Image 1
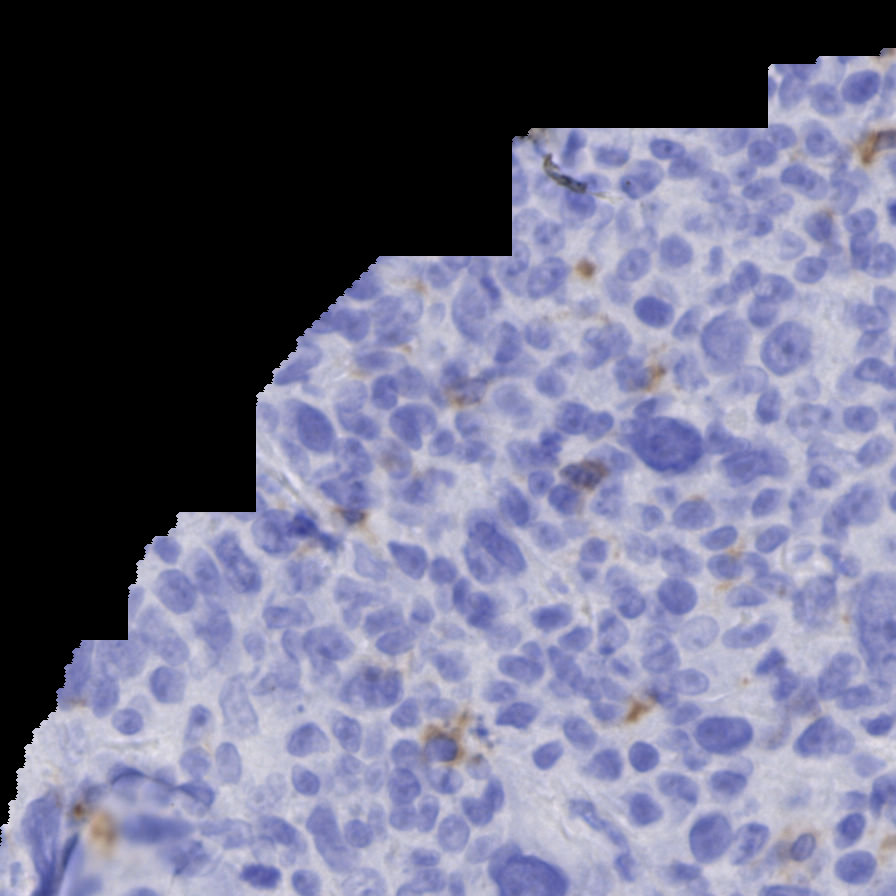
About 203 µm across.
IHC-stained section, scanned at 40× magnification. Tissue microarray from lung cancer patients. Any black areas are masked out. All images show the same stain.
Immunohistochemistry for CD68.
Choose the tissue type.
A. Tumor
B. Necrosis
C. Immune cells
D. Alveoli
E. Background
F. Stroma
A. Tumor
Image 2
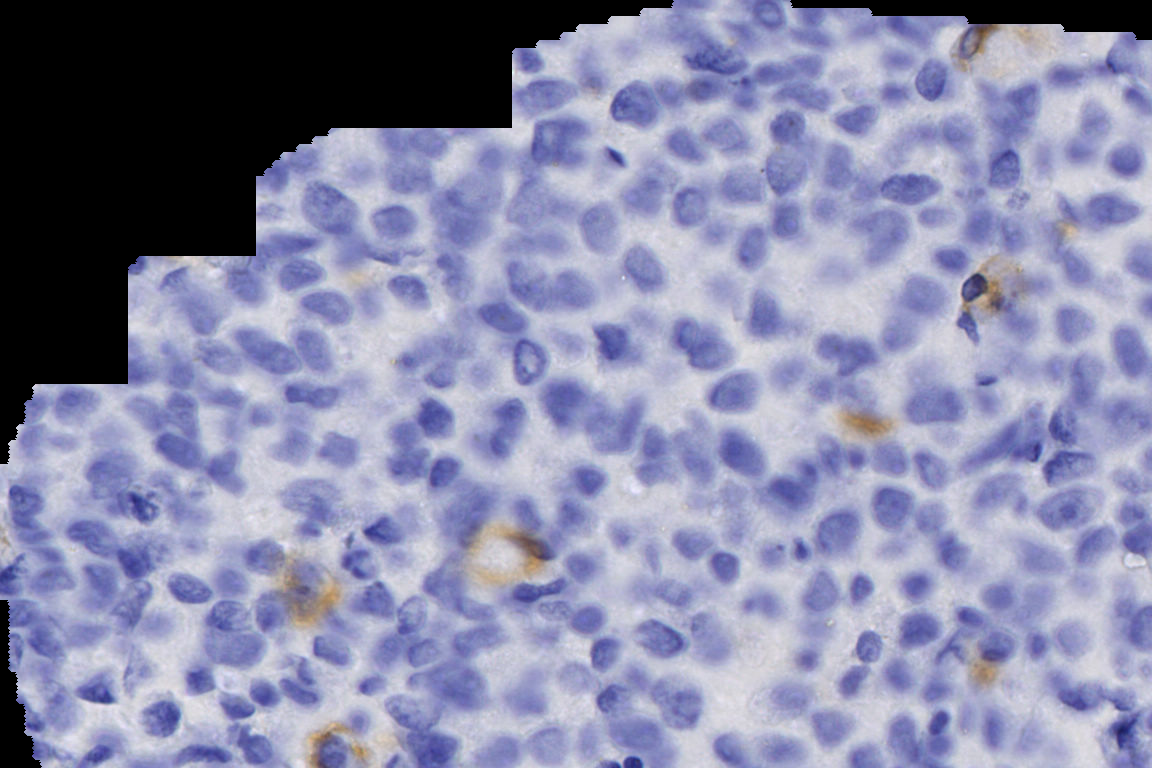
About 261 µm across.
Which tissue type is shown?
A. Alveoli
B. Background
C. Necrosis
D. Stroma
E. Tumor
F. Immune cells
E. Tumor